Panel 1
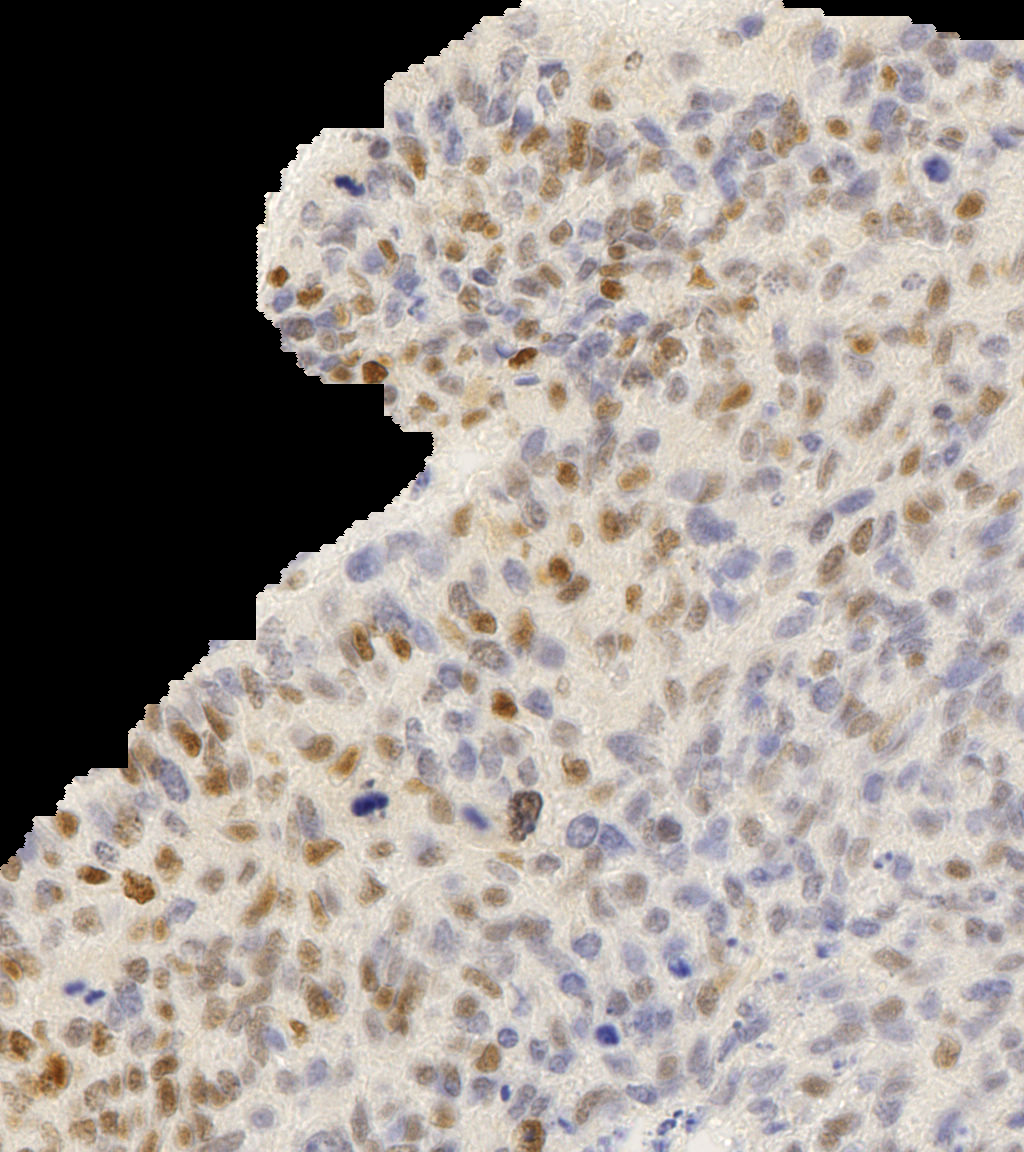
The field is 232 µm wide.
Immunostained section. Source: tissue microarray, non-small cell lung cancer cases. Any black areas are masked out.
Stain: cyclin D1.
This field shows tumor cells.
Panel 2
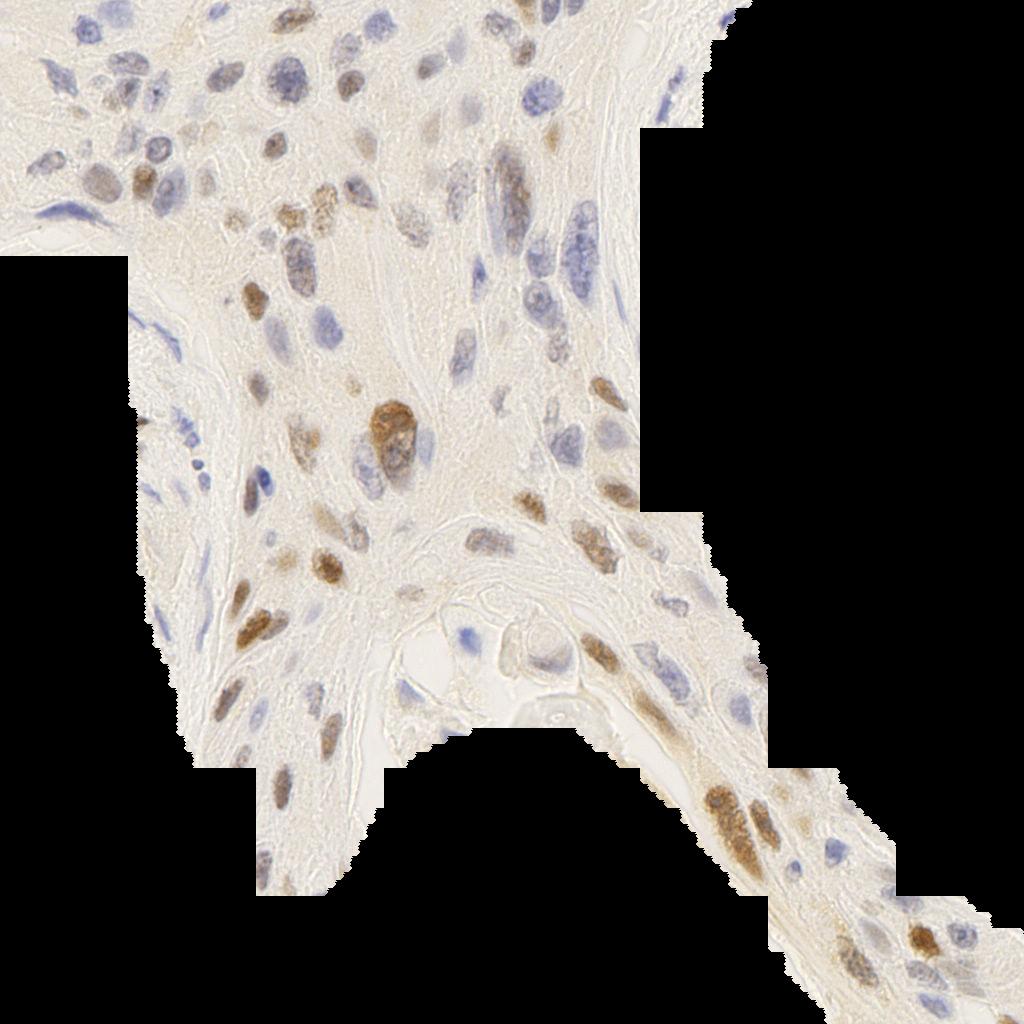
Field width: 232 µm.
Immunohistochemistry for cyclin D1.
Tissue type: tumor cells.